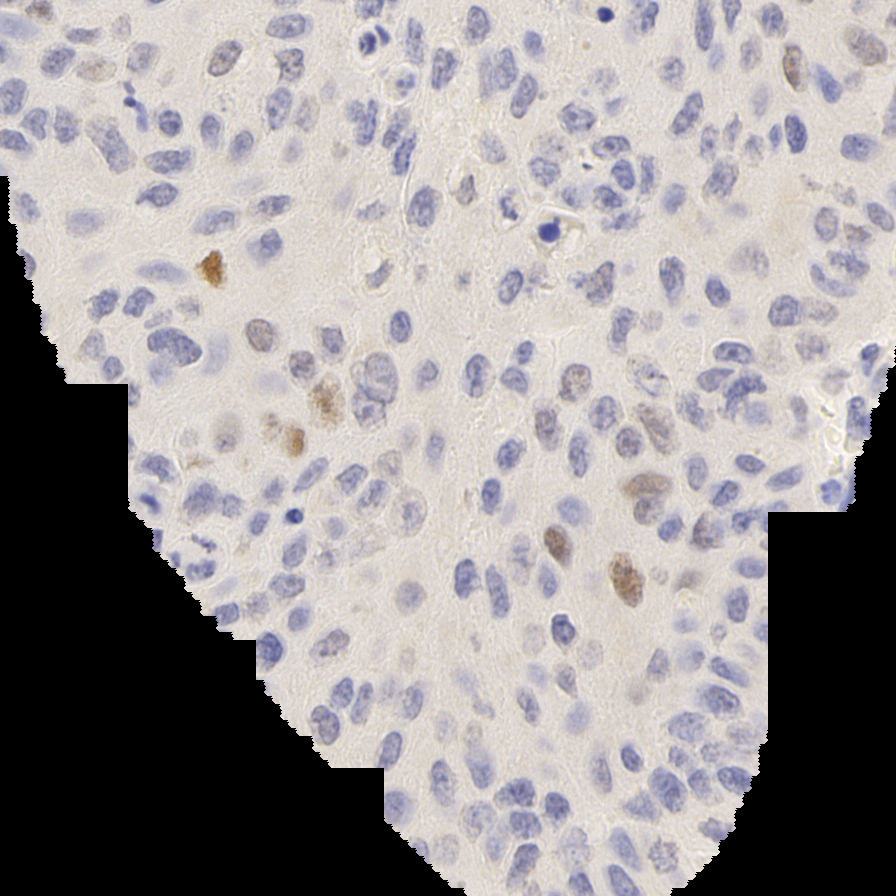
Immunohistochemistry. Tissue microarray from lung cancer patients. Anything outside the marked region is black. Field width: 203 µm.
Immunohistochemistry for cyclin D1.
Tissue type: tumor tissue.